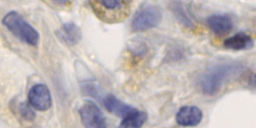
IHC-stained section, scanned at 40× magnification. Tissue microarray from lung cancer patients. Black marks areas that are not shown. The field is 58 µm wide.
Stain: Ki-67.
Alveoli.